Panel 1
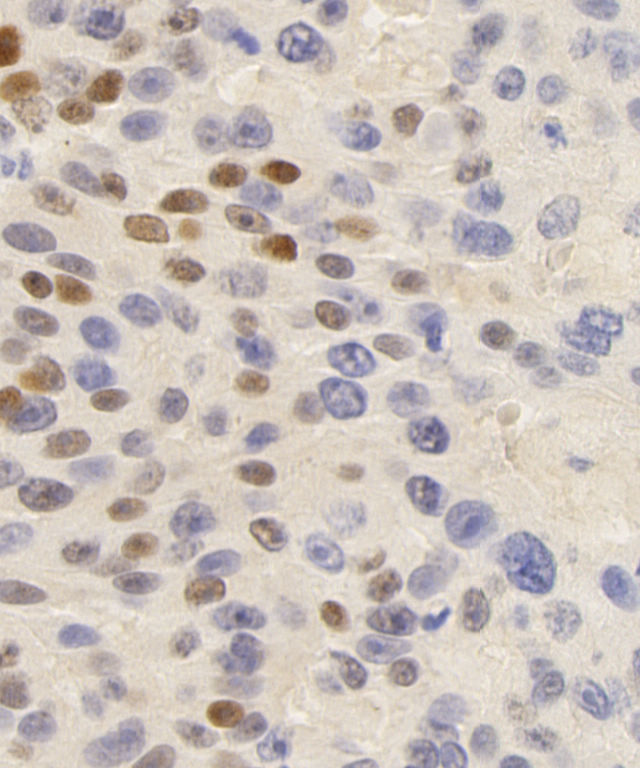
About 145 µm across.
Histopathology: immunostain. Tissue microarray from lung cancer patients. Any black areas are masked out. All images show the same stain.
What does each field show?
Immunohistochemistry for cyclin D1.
Tumor tissue.
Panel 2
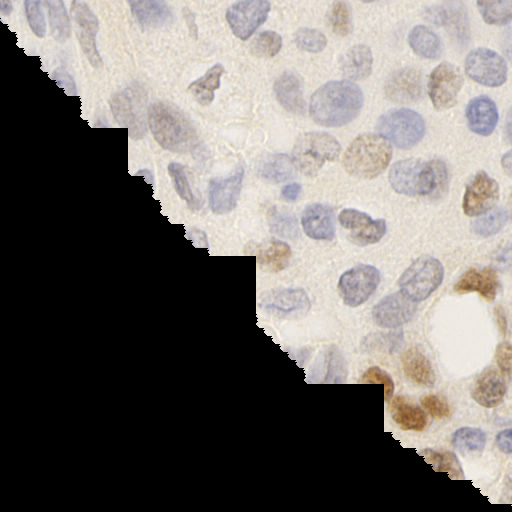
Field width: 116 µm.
Tumor tissue.
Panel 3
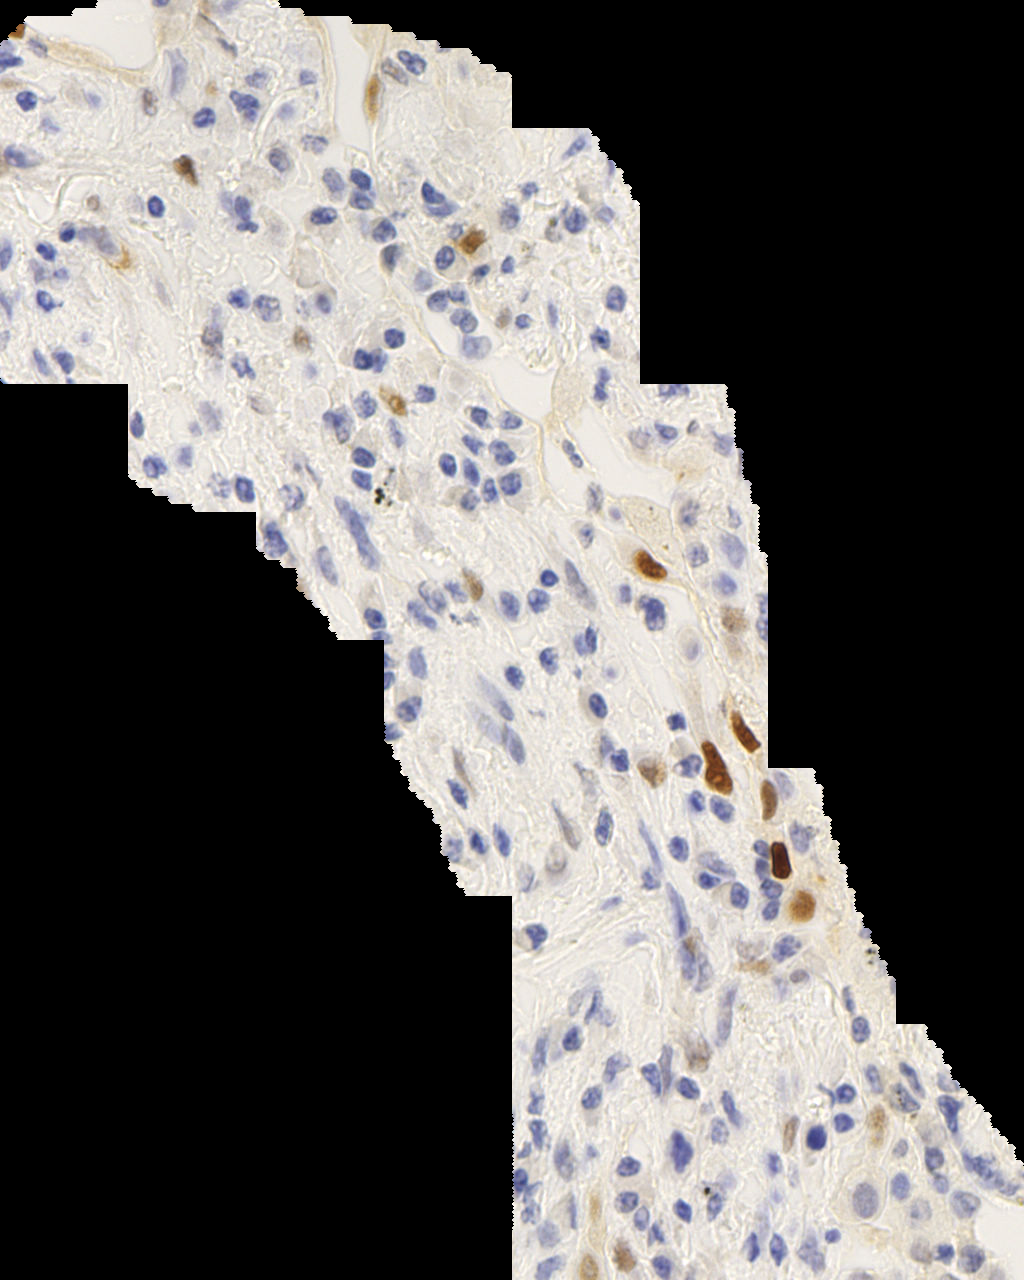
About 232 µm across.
Stromal tissue.
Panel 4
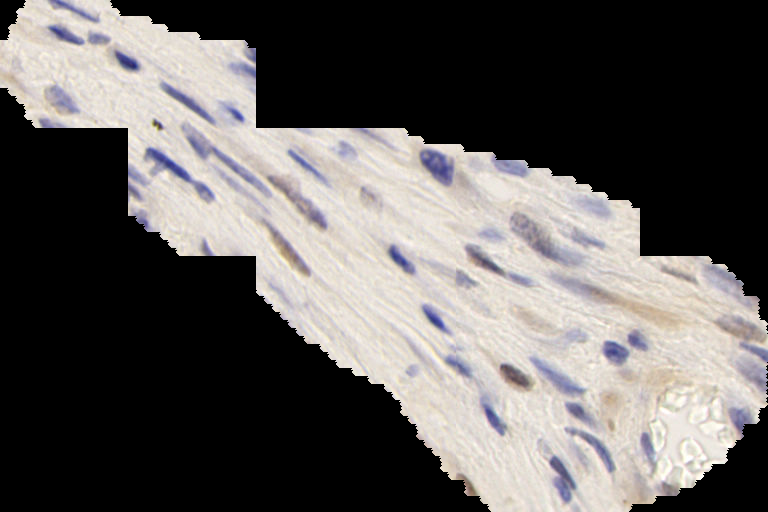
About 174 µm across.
Stromal tissue.